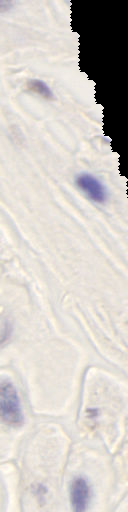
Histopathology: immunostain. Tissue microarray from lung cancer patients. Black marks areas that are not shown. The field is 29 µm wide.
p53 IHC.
The region was marked as tumor tissue.